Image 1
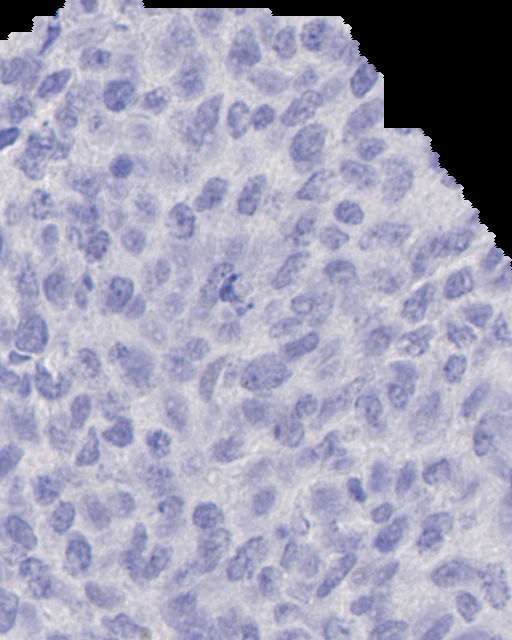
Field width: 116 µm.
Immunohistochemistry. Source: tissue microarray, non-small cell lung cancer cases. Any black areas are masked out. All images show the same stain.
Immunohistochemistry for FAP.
Predominantly tumor cells.
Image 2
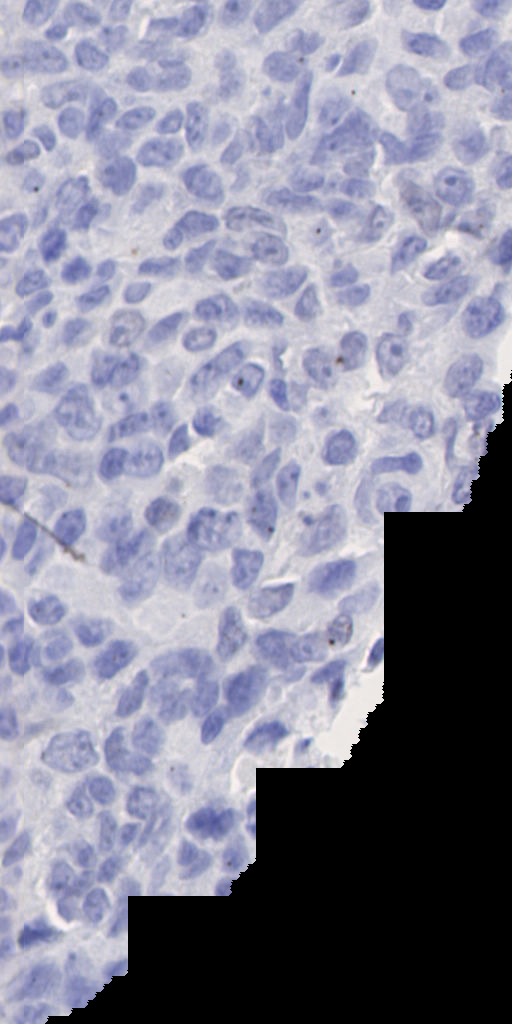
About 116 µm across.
Tumor cells.
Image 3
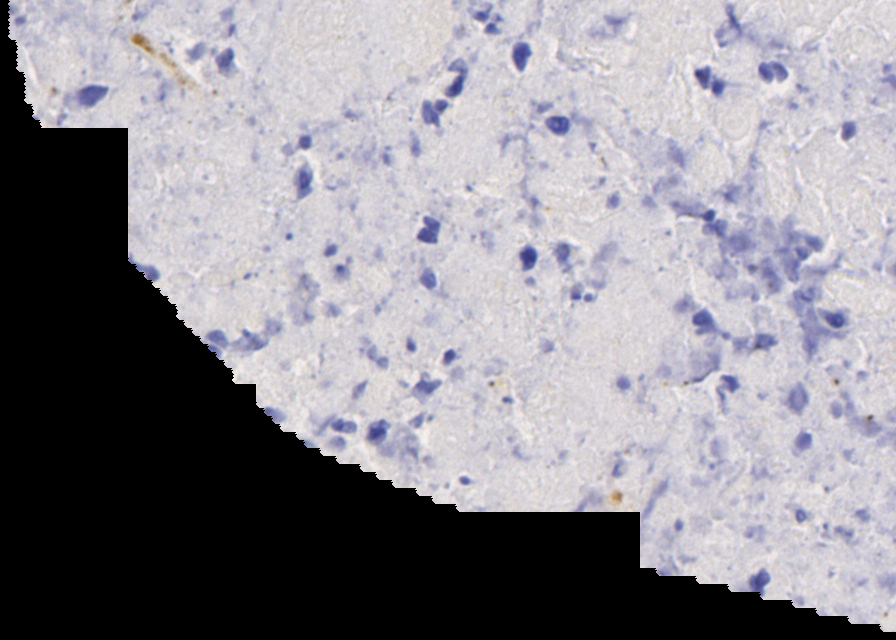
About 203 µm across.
The region was marked as necrotic tissue.
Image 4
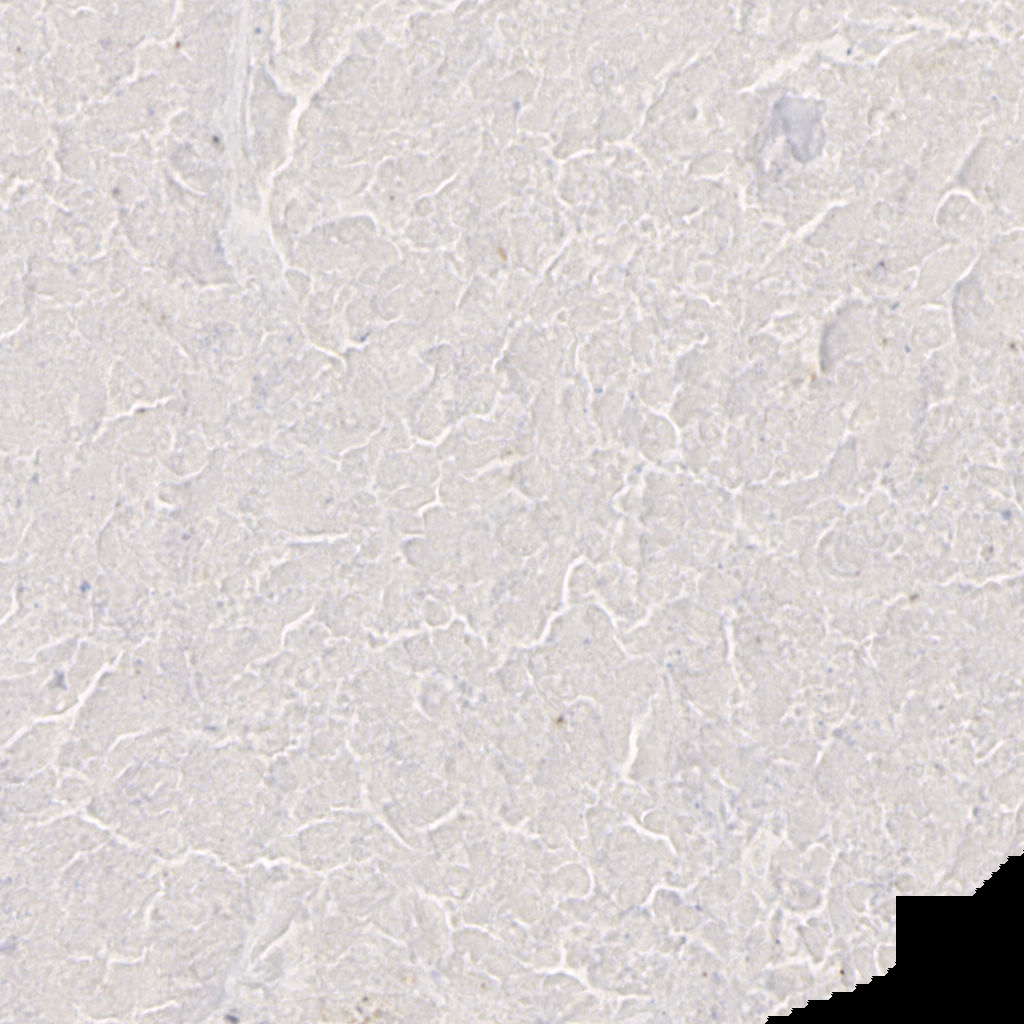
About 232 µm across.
The region was marked as necrotic tissue.